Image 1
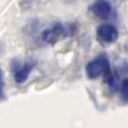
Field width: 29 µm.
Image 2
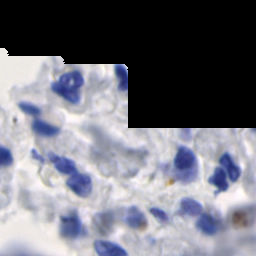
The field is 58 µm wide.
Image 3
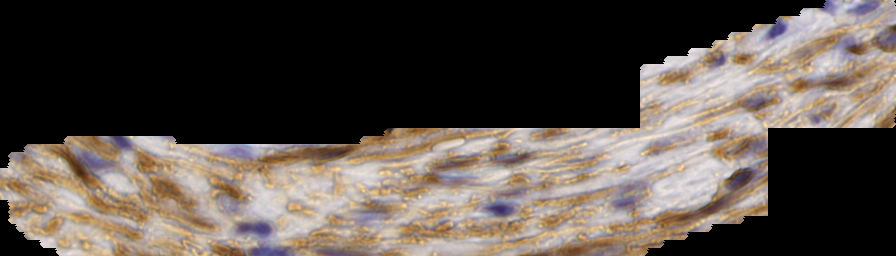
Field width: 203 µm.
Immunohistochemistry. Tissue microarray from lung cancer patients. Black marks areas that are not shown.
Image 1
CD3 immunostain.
Tissue type: alveolar tissue.
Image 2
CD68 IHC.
The field consists mainly of alveolar tissue.
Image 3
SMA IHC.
The field consists mainly of stromal tissue.